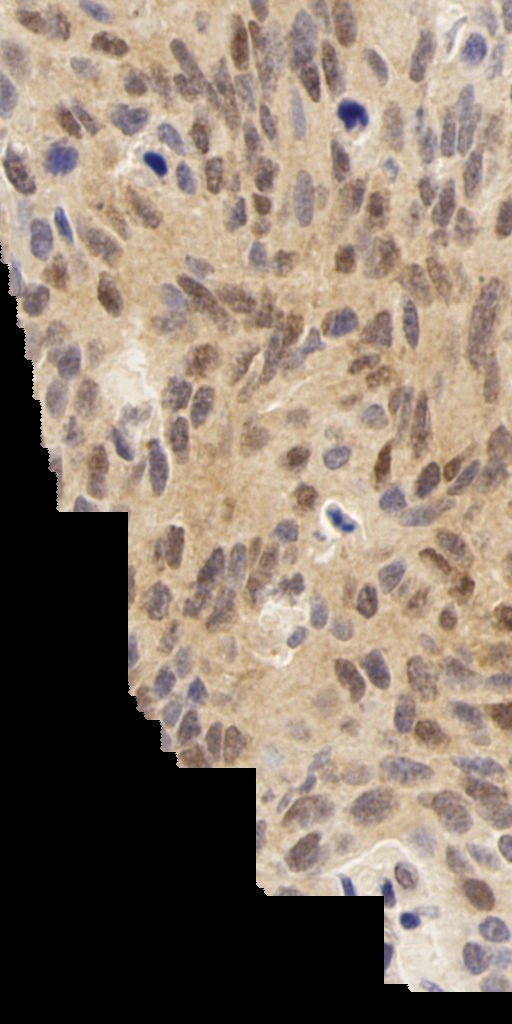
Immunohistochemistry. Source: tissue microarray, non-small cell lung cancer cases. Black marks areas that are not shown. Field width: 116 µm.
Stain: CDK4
Tissue: tumor